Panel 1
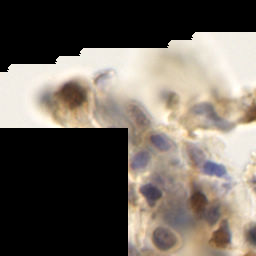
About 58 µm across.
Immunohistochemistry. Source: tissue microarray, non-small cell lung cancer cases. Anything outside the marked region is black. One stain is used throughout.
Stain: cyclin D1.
The region was marked as alveolar tissue.
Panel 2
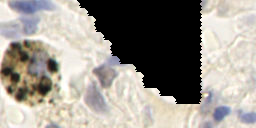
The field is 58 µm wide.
This field shows alveolar tissue.